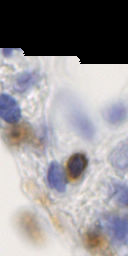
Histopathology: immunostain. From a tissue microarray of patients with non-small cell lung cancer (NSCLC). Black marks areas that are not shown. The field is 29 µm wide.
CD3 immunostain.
This field shows alveoli.